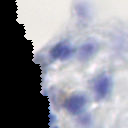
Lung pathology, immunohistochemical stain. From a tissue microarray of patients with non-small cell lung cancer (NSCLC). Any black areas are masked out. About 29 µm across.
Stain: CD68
Tissue: alveoli